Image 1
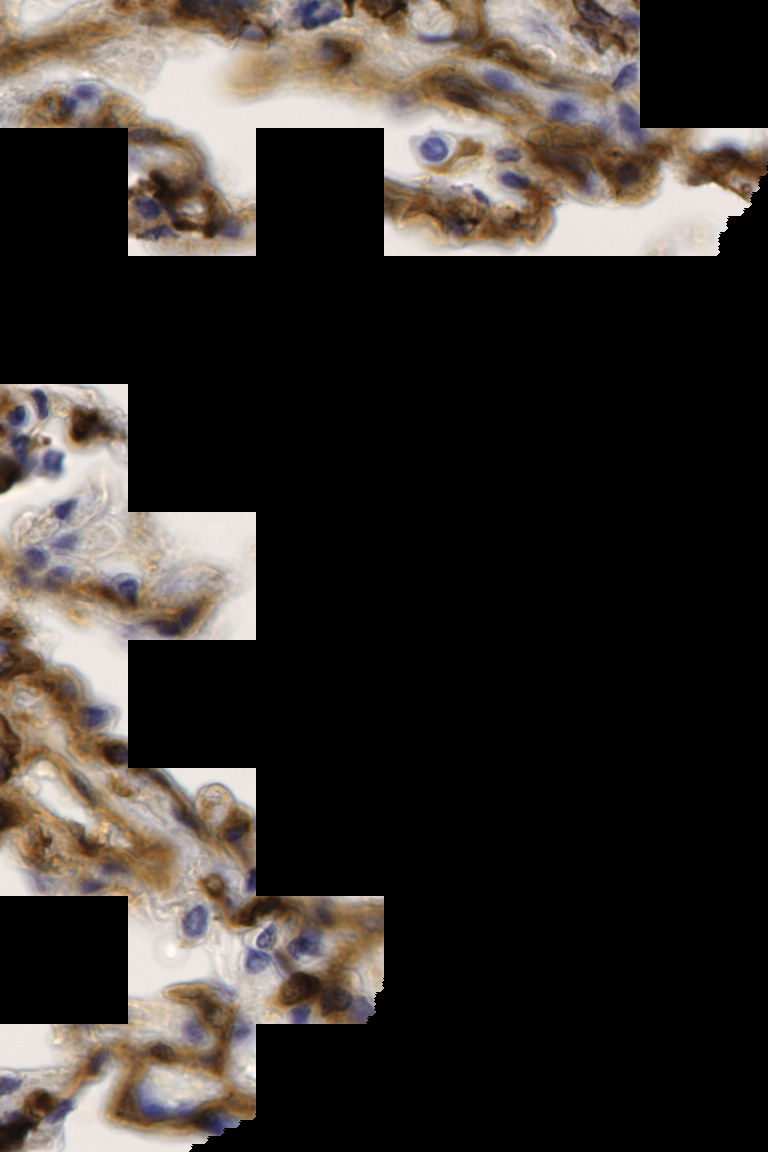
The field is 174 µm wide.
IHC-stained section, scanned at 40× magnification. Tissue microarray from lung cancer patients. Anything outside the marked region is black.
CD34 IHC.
Tissue type: alveoli.
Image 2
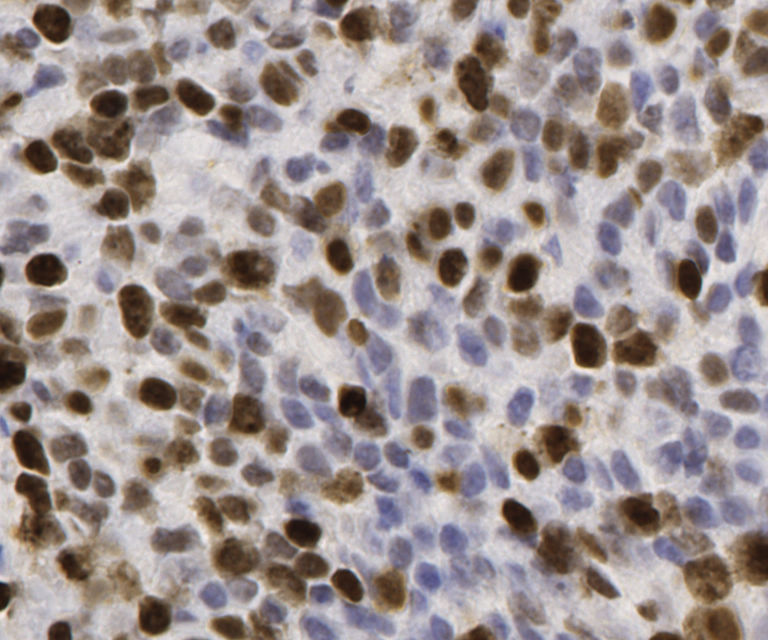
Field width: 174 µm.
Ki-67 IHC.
Predominantly tumor cells.
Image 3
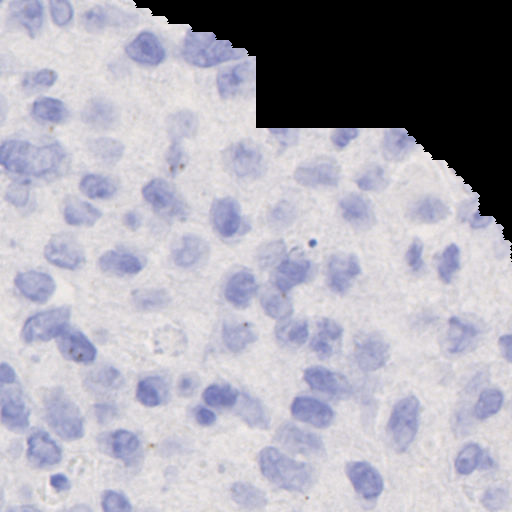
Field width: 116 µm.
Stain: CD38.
The field consists mainly of tumor cells.